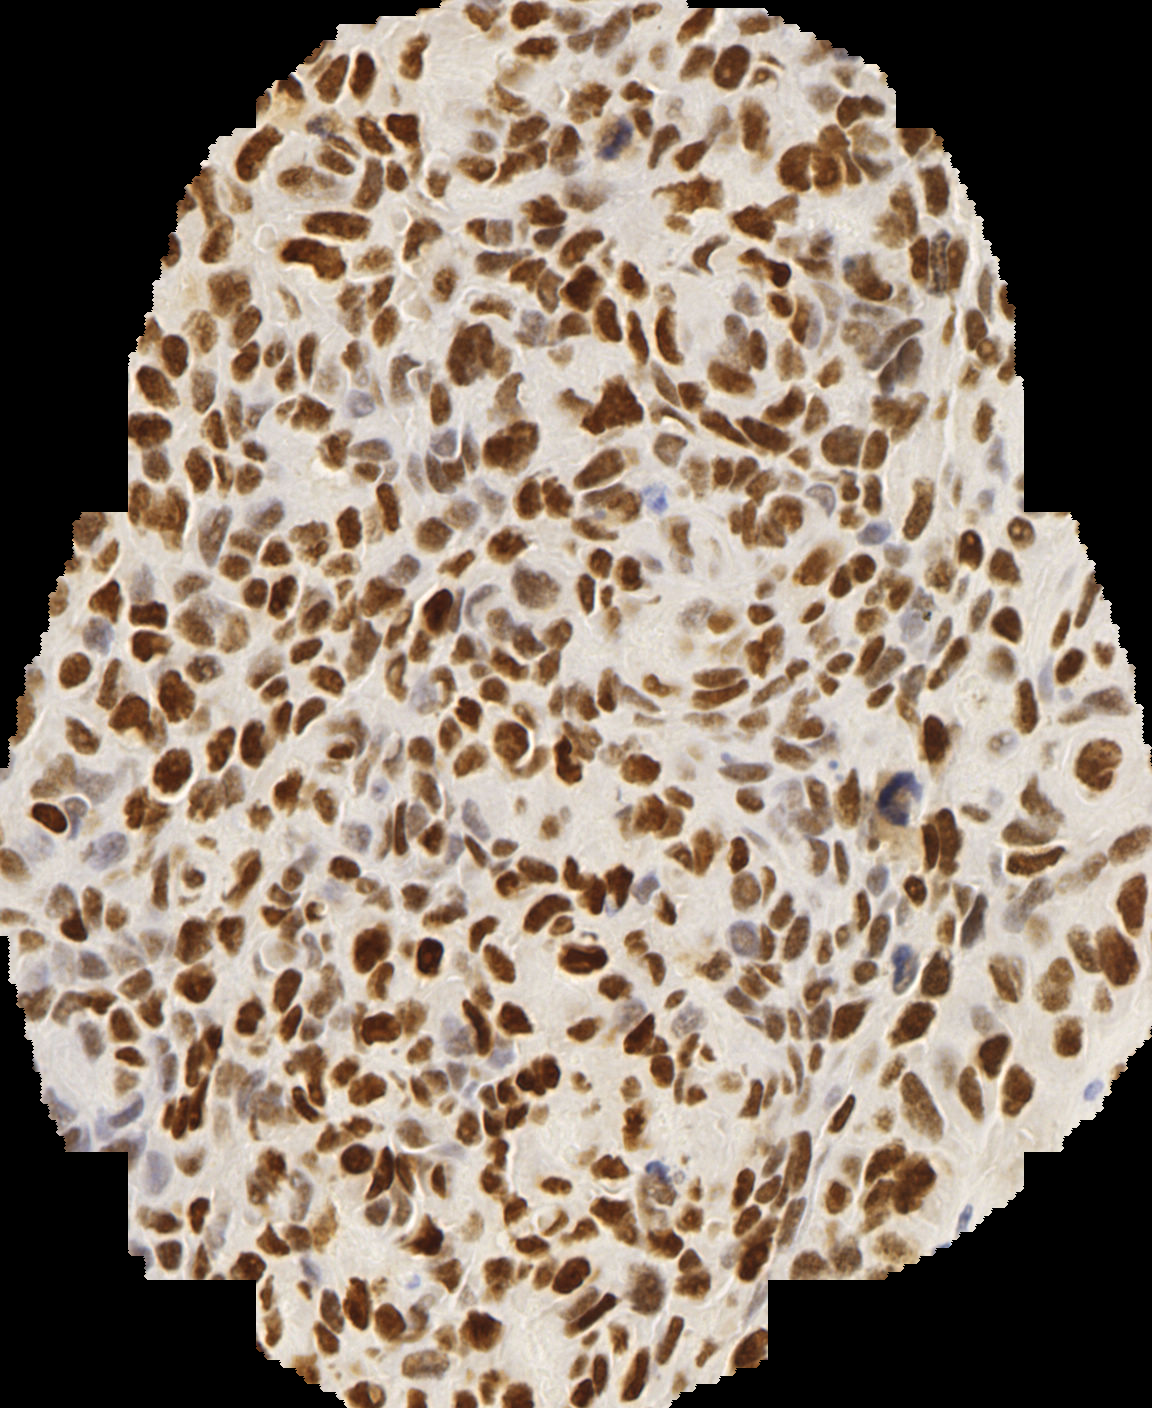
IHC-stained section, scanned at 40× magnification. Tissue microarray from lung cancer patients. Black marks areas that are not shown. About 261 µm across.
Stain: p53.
Tumor cells.